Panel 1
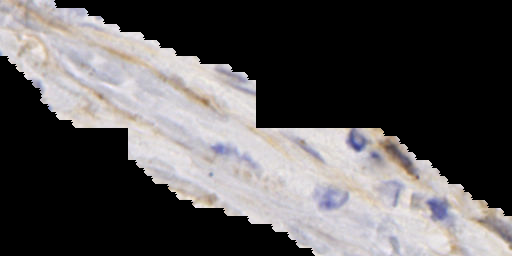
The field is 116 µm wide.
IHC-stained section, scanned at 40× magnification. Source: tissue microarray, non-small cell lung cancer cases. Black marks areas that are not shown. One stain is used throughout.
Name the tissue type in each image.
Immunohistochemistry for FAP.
Stroma.
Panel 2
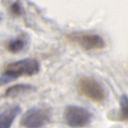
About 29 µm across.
Alveolar tissue.
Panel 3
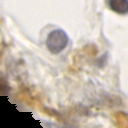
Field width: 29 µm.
Alveolar tissue.